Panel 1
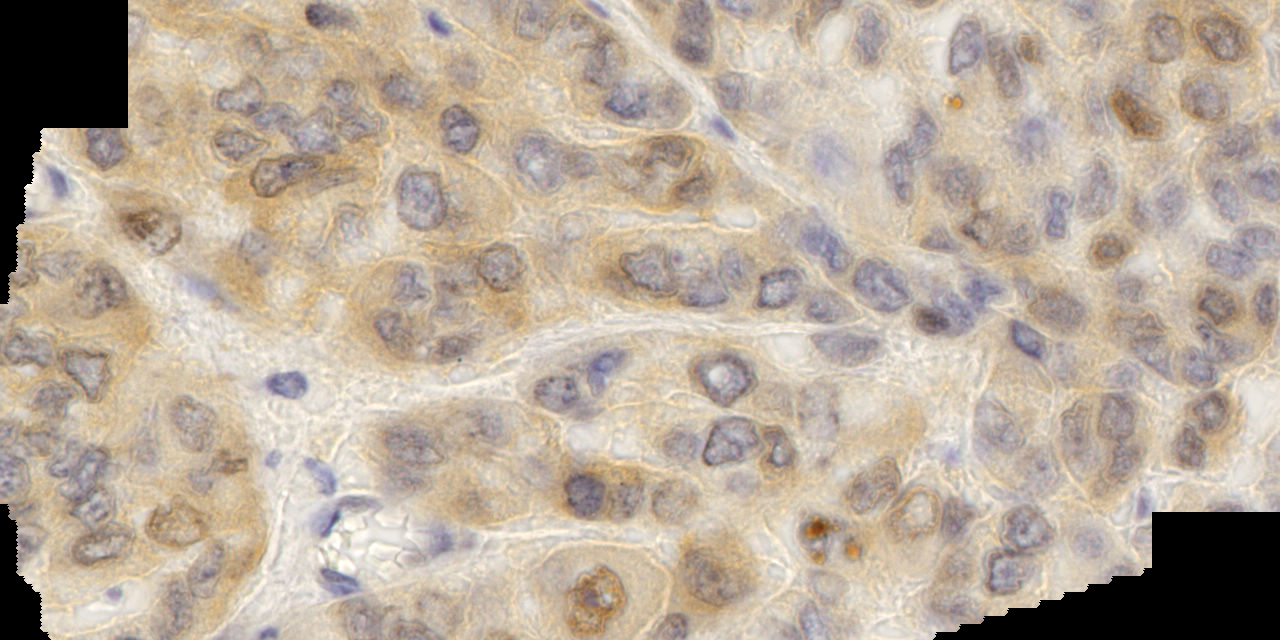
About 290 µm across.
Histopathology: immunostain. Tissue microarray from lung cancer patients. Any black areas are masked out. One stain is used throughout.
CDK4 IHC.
Tumor.
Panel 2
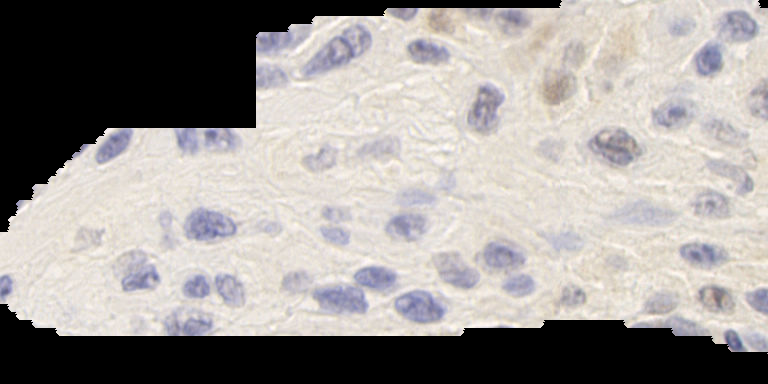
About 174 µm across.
Predominantly tumor.
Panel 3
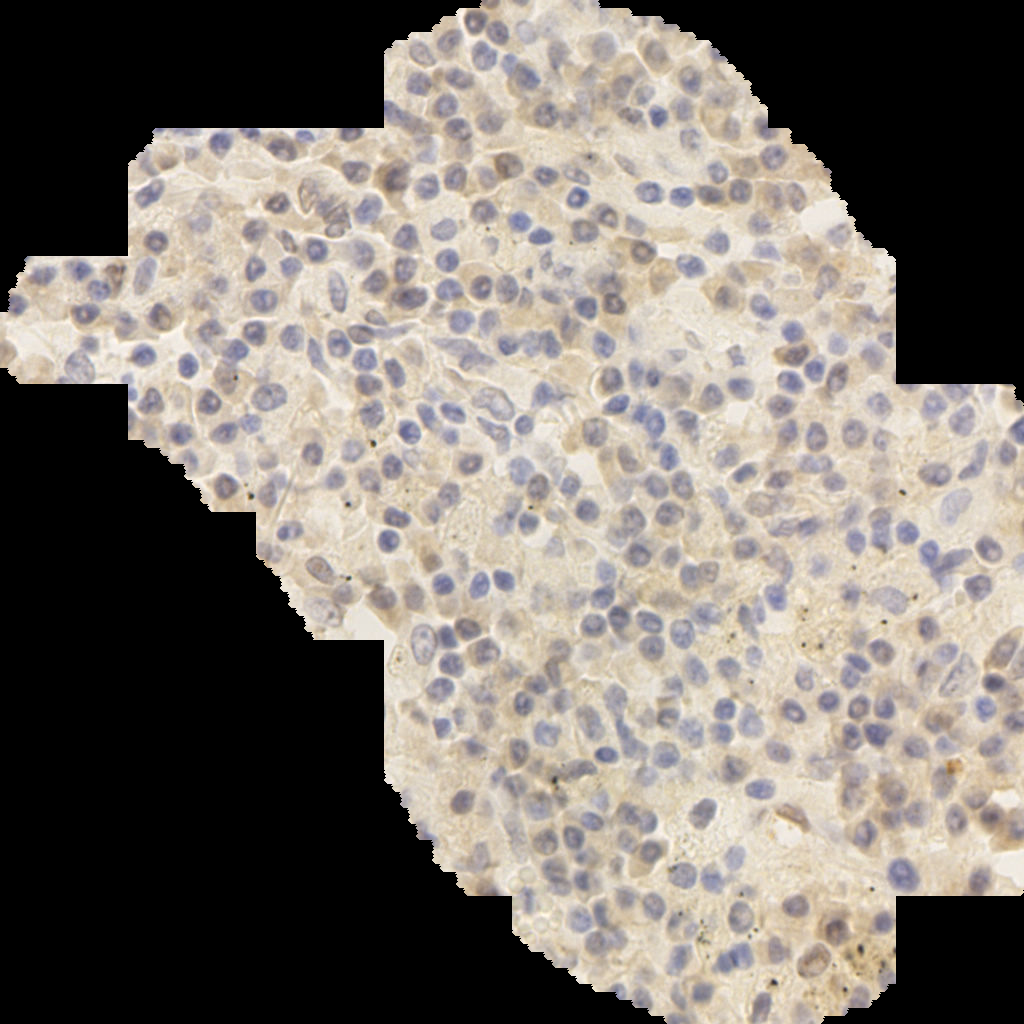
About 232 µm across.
The region was marked as immune cells.